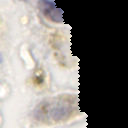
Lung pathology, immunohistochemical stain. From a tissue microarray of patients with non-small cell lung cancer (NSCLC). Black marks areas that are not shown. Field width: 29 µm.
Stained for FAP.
Tissue type: alveolar tissue.